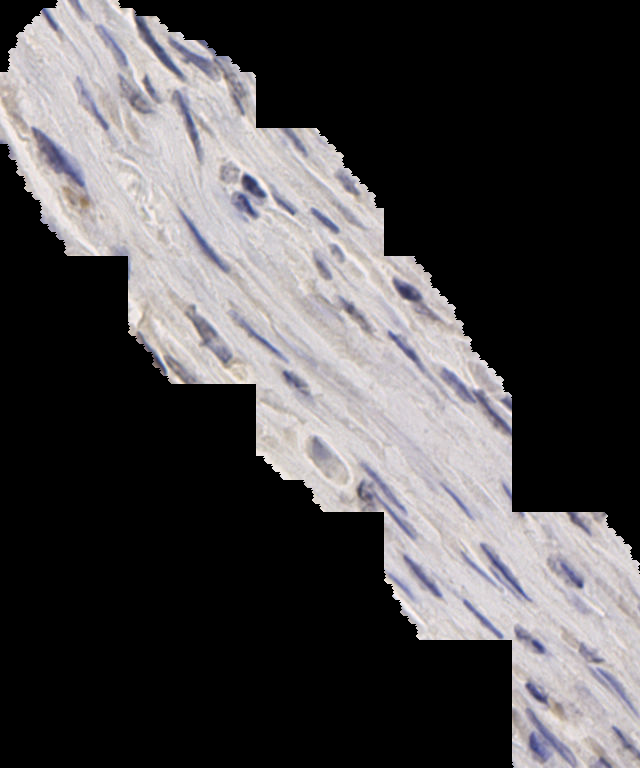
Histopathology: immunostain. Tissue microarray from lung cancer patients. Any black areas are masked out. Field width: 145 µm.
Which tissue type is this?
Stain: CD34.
Stroma.